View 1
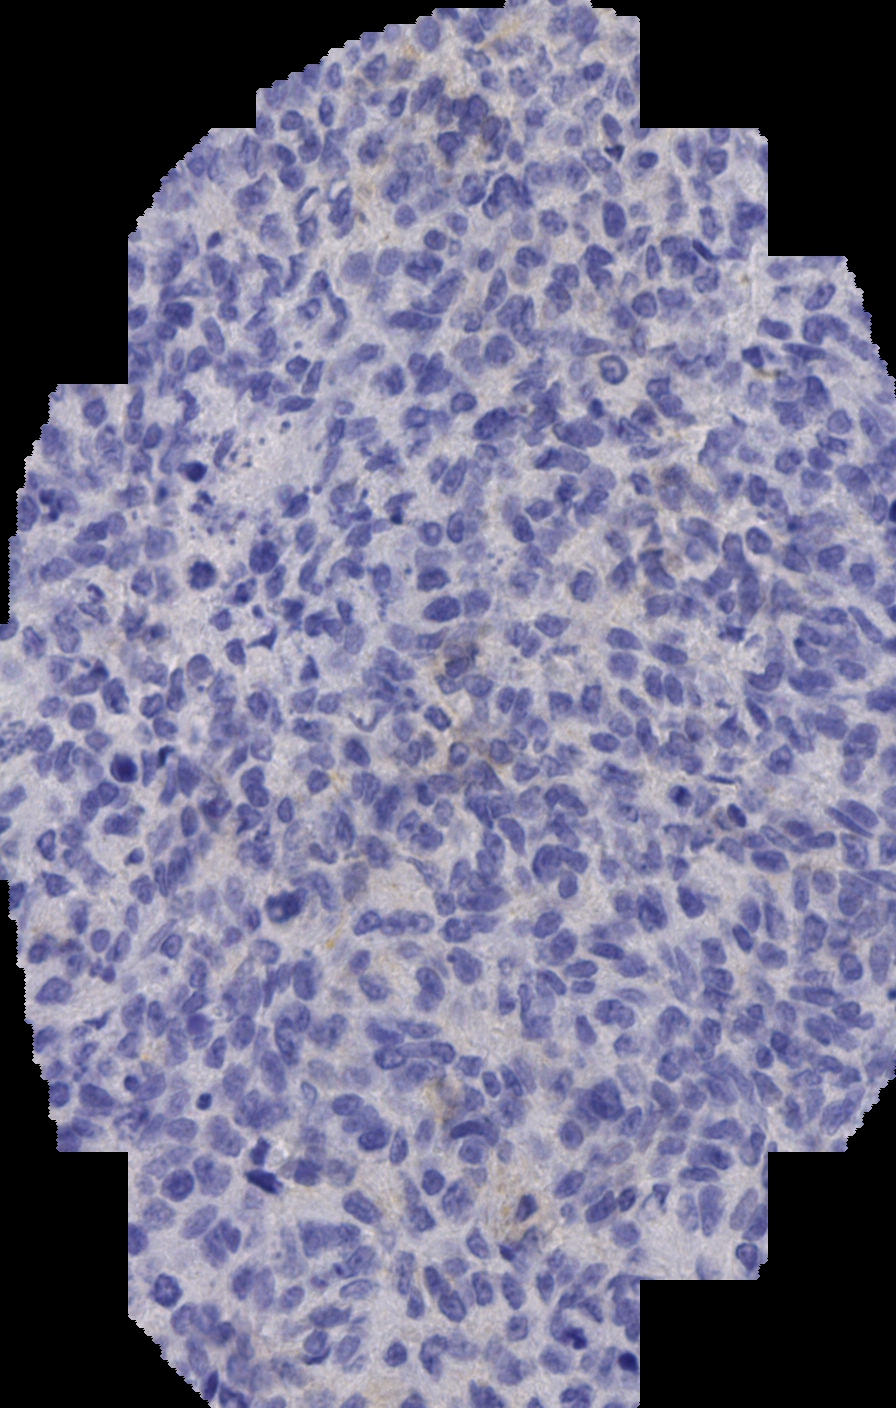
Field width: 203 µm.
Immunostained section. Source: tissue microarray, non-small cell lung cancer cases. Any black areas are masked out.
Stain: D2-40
Tissue: tumor
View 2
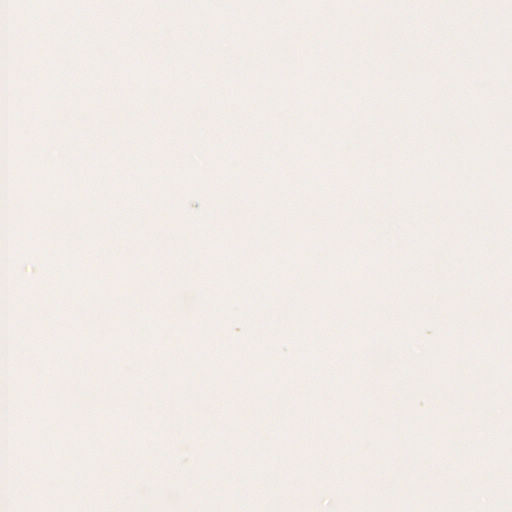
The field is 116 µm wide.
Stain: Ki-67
Tissue: background
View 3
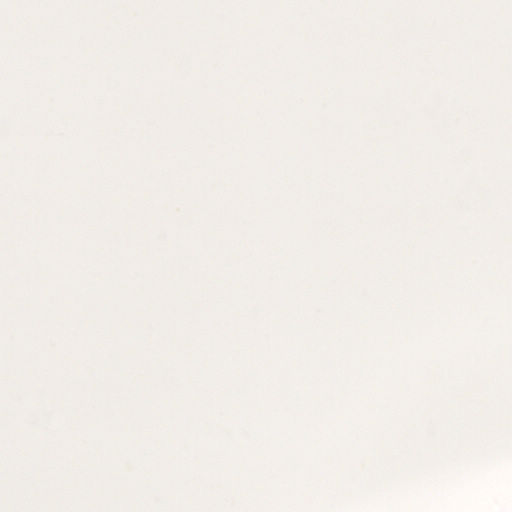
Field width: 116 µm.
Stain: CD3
Tissue: background